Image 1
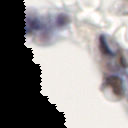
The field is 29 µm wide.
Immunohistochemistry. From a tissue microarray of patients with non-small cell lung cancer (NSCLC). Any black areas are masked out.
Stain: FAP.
The field consists mainly of alveoli.
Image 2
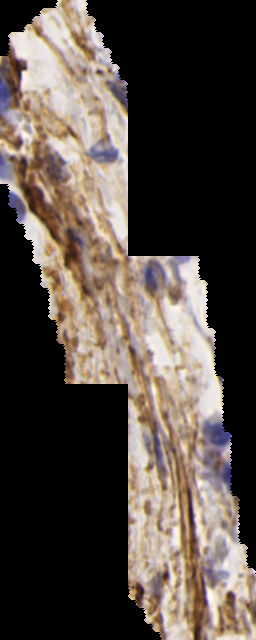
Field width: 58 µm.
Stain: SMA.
This field shows stroma.
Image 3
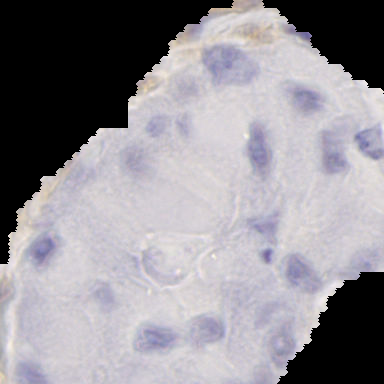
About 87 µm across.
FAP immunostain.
This field shows tumor cells.